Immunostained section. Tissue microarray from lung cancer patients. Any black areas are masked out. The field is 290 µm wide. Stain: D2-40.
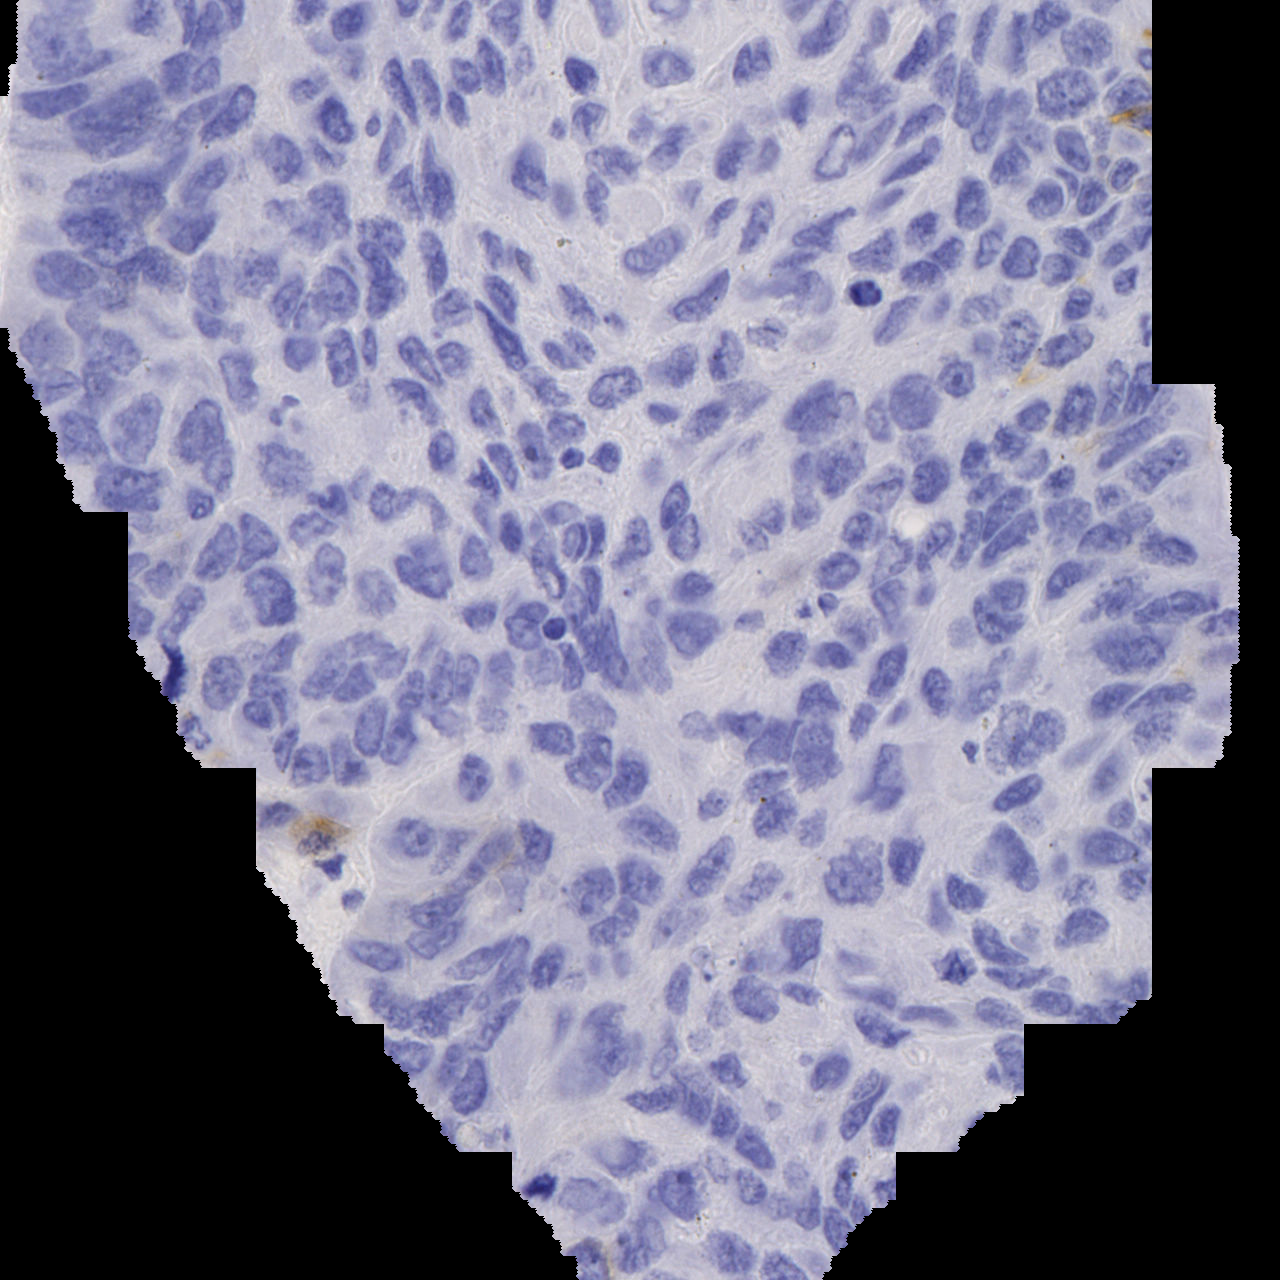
Tissue: tumor